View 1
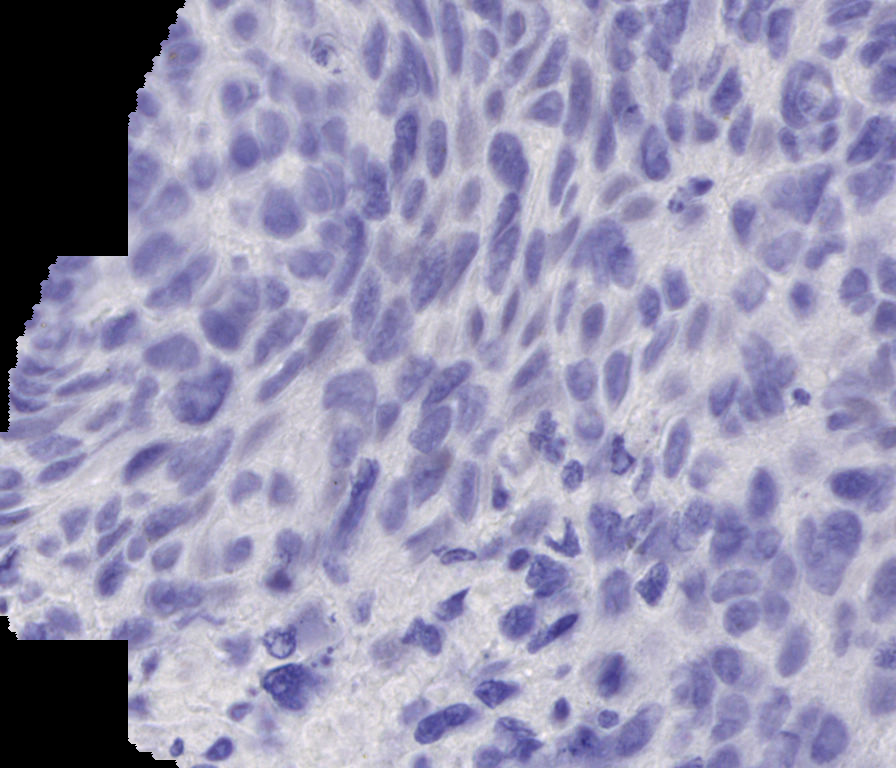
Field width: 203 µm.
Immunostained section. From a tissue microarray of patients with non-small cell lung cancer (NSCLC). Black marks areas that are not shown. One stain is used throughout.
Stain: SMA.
Tumor tissue.
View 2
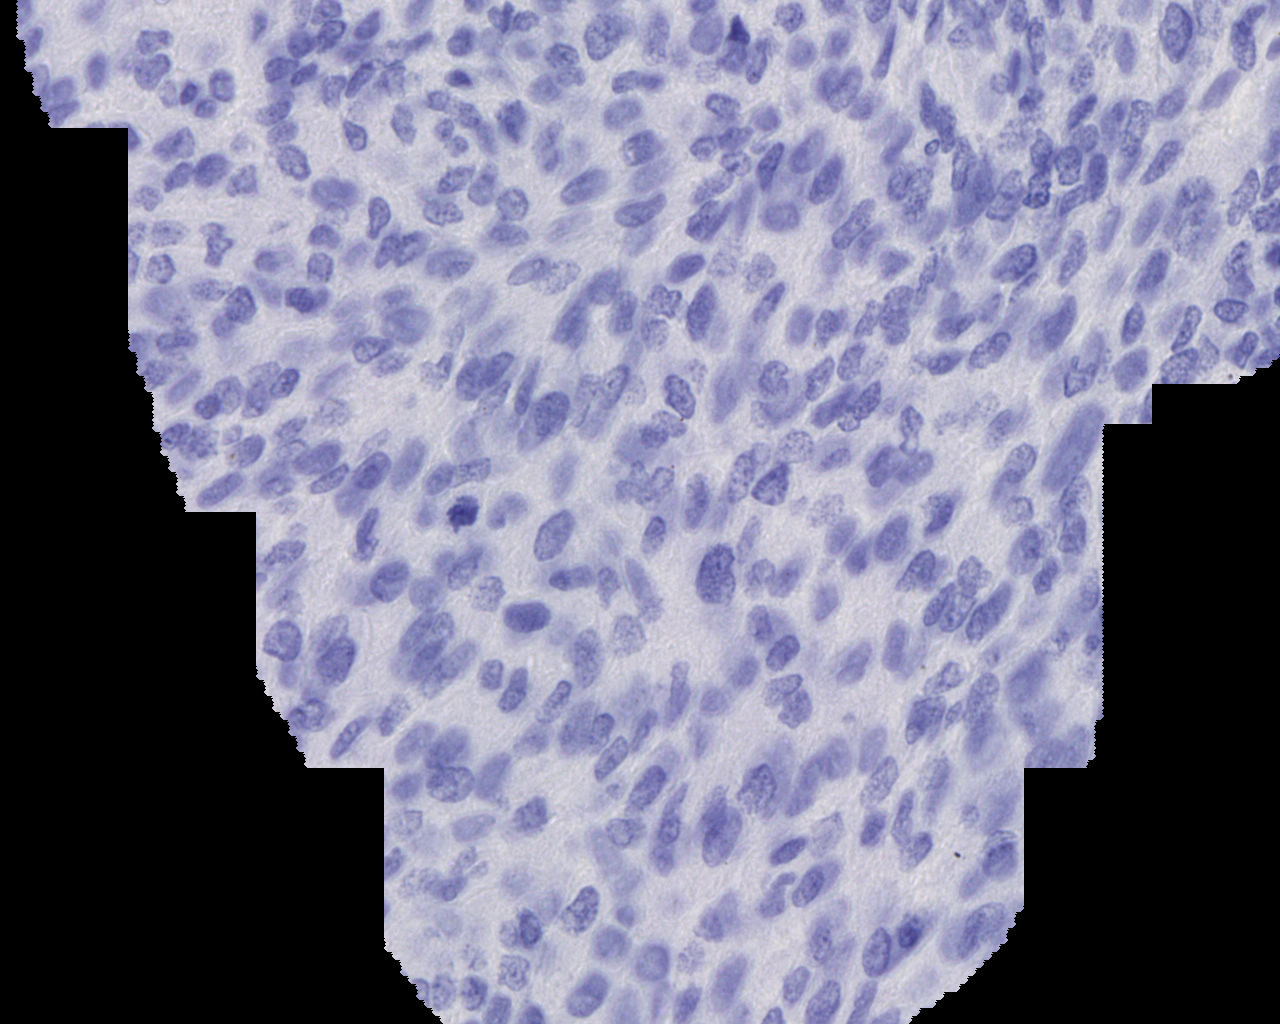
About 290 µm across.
Predominantly tumor tissue.